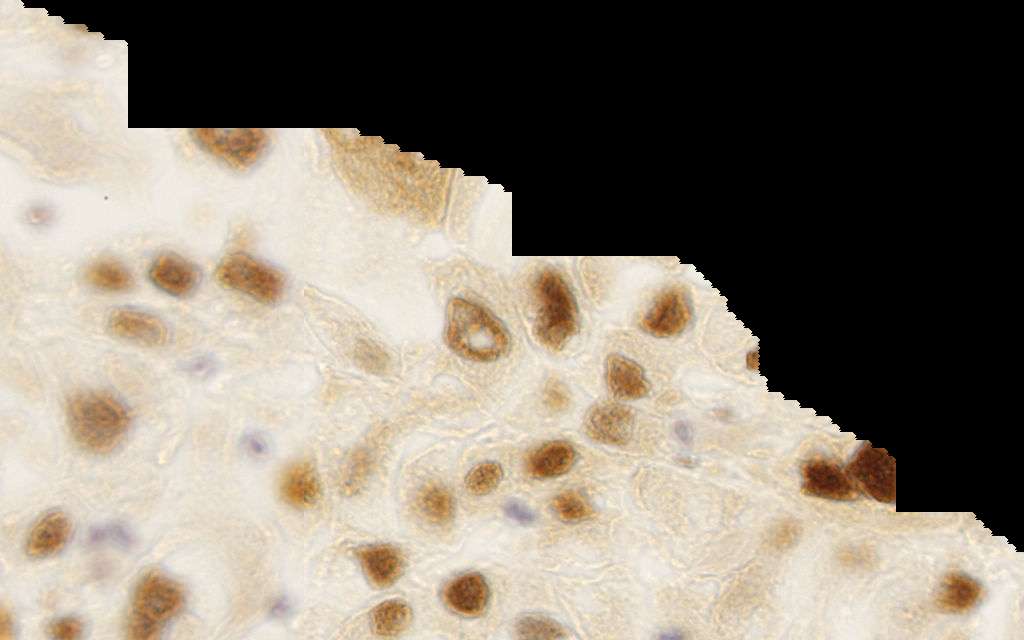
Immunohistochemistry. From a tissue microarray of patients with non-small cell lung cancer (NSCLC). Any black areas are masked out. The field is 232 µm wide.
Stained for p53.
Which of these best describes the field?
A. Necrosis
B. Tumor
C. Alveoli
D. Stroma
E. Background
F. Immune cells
B. Tumor